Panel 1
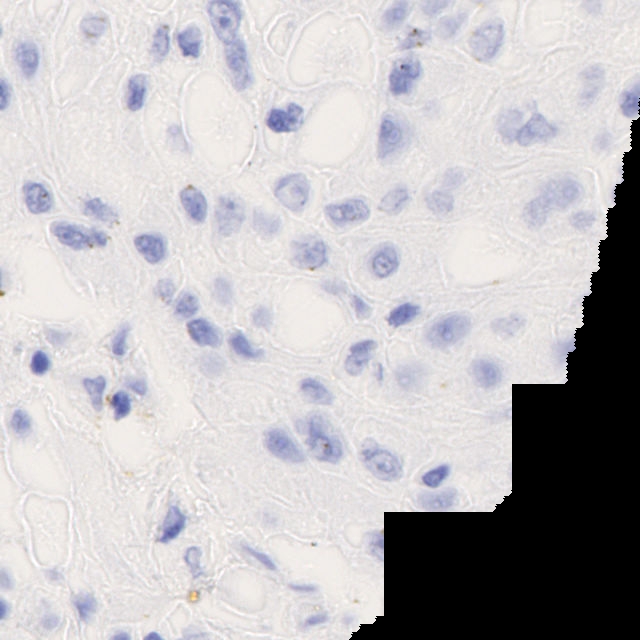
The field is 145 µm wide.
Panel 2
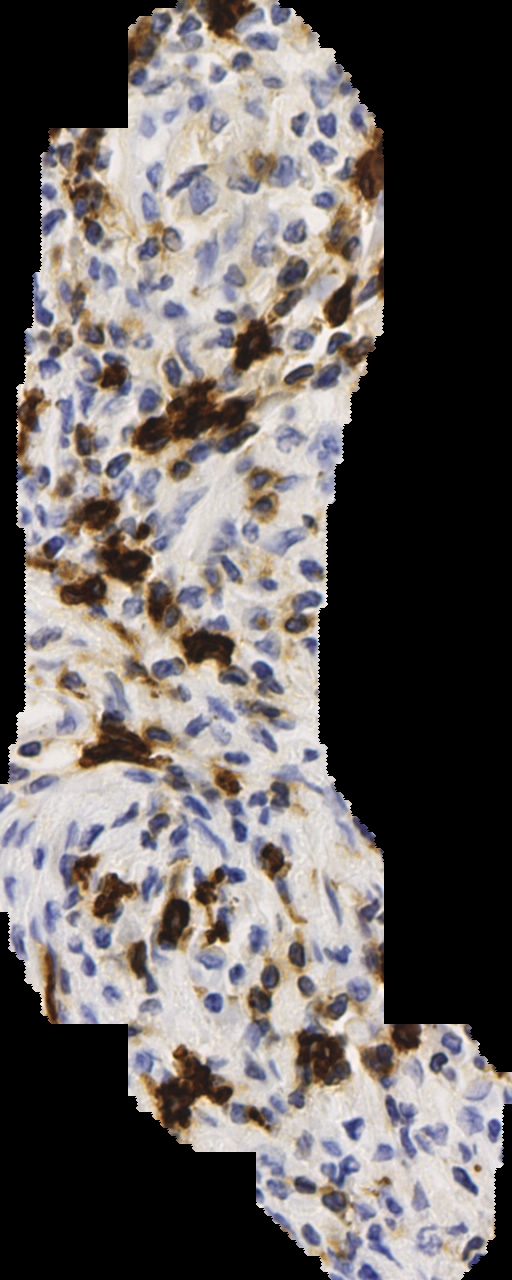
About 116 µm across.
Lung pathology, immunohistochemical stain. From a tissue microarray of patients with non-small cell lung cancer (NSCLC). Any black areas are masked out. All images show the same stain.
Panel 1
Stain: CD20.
Predominantly tumor tissue.
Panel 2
The field consists mainly of immune cells.